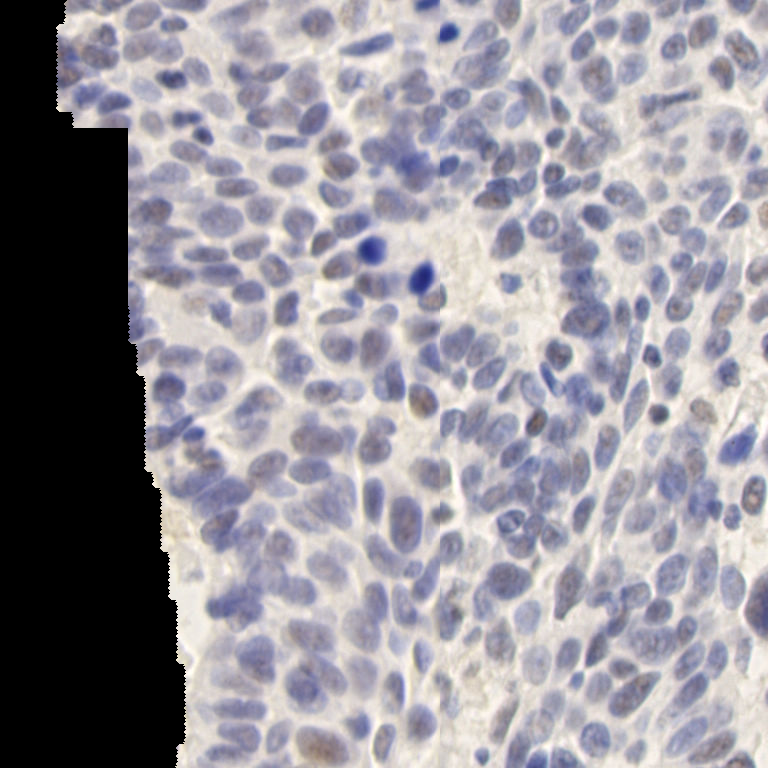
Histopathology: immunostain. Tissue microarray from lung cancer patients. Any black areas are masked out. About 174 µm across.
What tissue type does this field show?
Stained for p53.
Tumor tissue.